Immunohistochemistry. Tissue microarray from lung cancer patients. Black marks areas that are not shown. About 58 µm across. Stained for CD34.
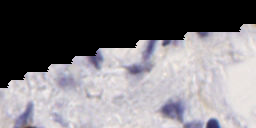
Tissue: stroma